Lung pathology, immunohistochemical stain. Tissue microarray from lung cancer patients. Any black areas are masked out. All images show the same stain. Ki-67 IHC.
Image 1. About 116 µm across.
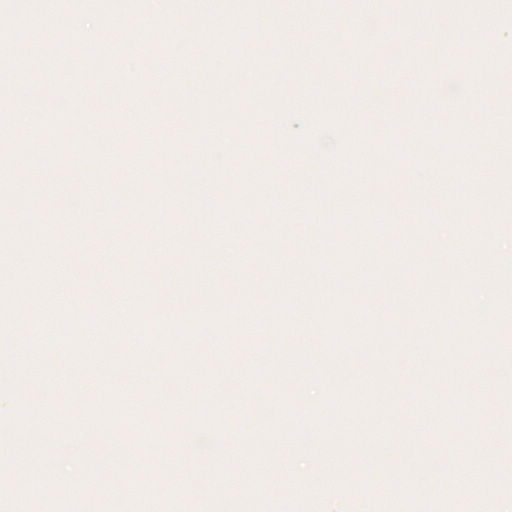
Background.
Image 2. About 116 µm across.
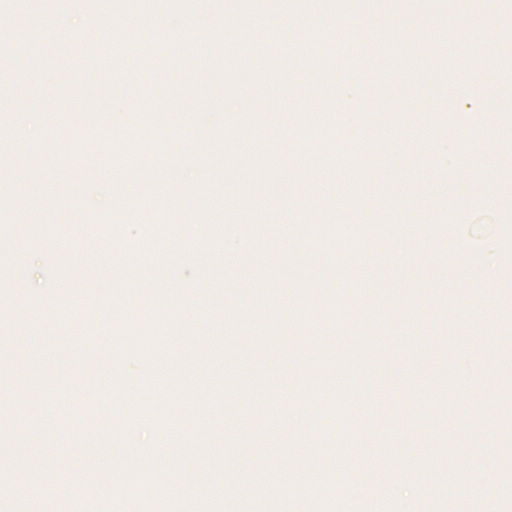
Background.
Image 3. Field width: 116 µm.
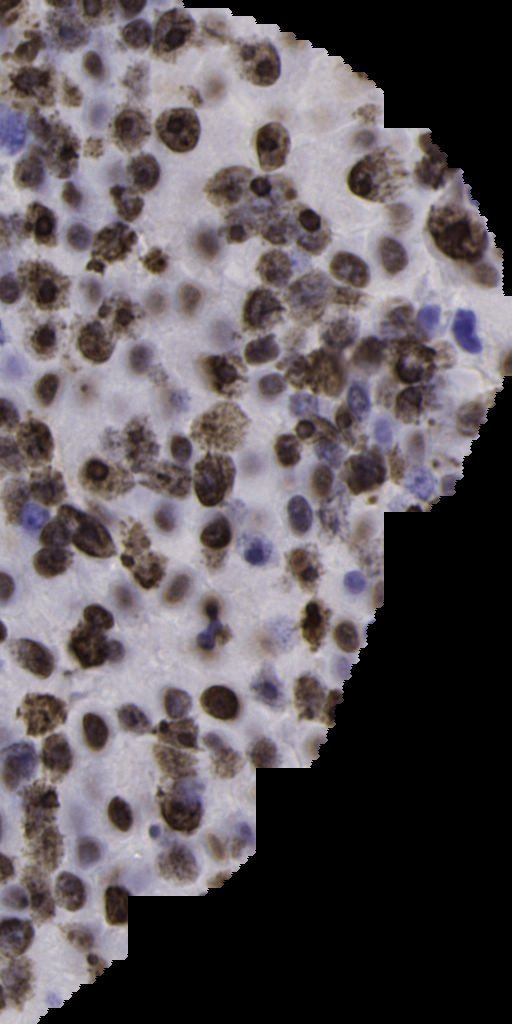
Tissue type: tumor.
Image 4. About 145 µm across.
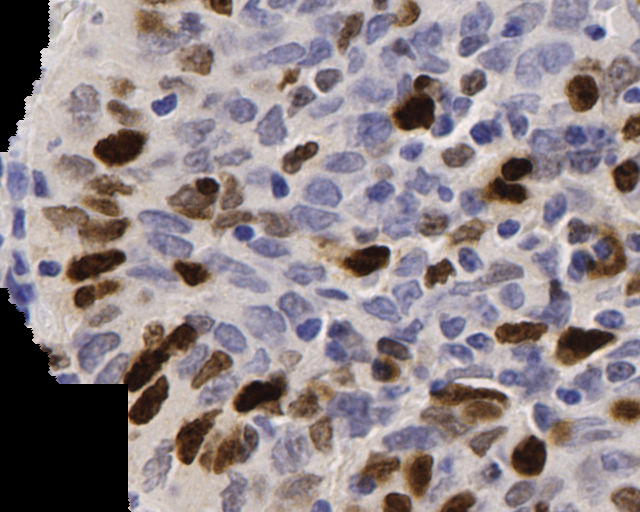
The region was marked as tumor.
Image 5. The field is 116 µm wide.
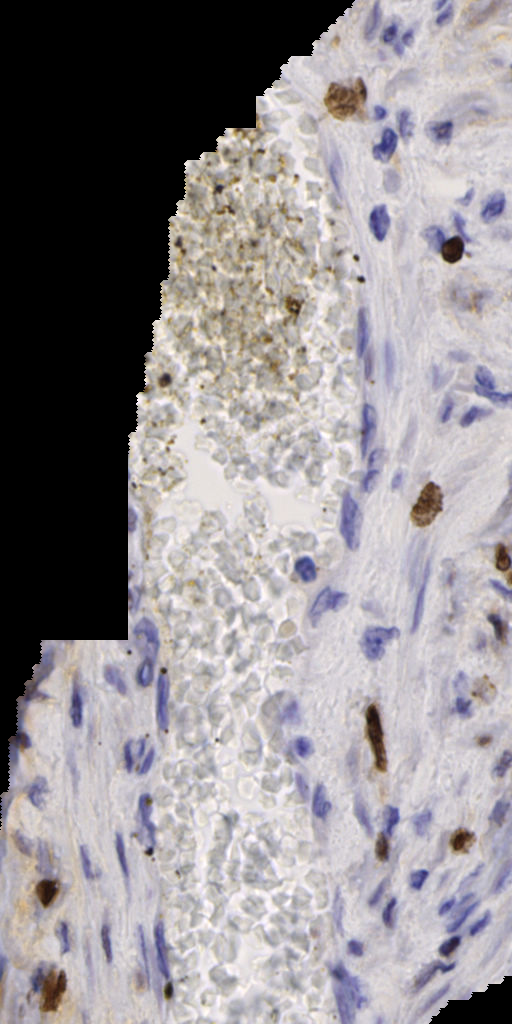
The field consists mainly of stroma.
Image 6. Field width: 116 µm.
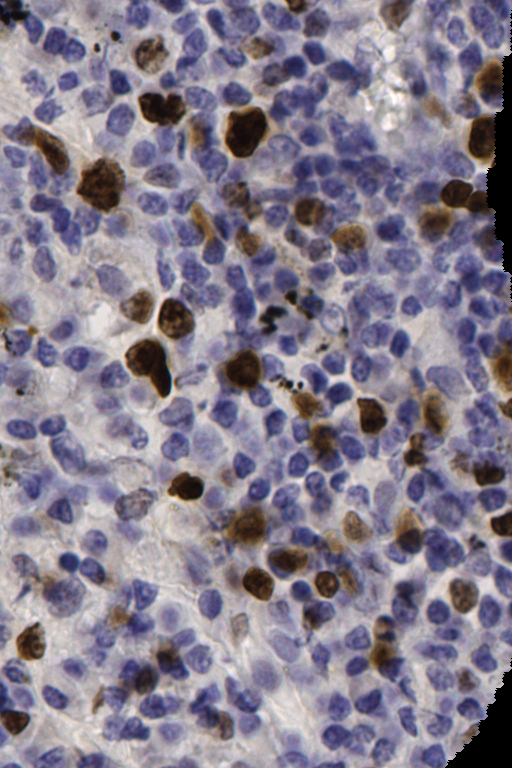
The field consists mainly of immune cells.